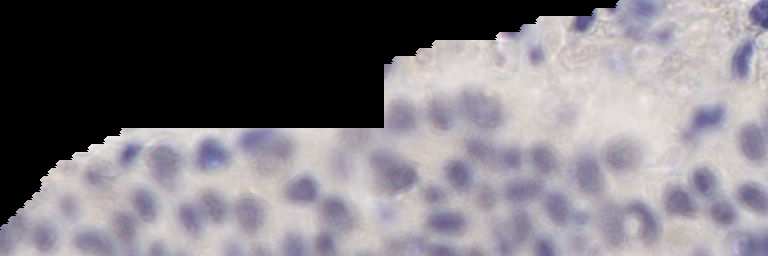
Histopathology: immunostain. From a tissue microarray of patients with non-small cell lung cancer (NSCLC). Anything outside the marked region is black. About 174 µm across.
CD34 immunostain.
Tissue type: tumor cells.